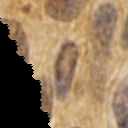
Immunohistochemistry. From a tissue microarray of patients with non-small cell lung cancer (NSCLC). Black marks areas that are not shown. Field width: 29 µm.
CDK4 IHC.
The region was marked as tumor cells.